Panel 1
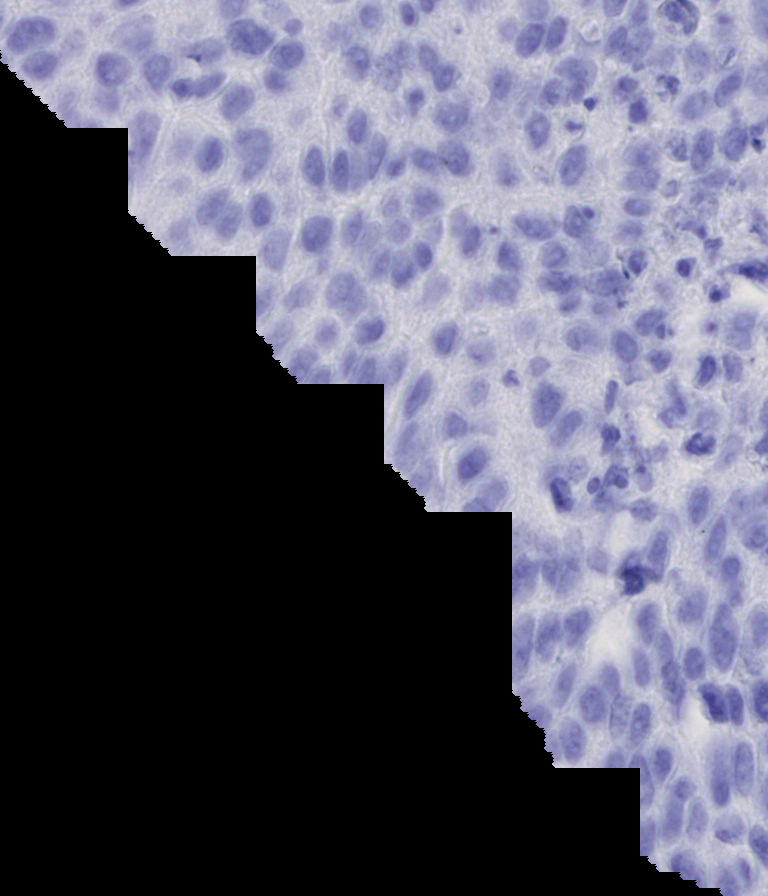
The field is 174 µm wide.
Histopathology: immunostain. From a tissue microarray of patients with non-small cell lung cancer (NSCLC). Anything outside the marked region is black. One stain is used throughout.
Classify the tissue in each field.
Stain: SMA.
Tumor tissue.
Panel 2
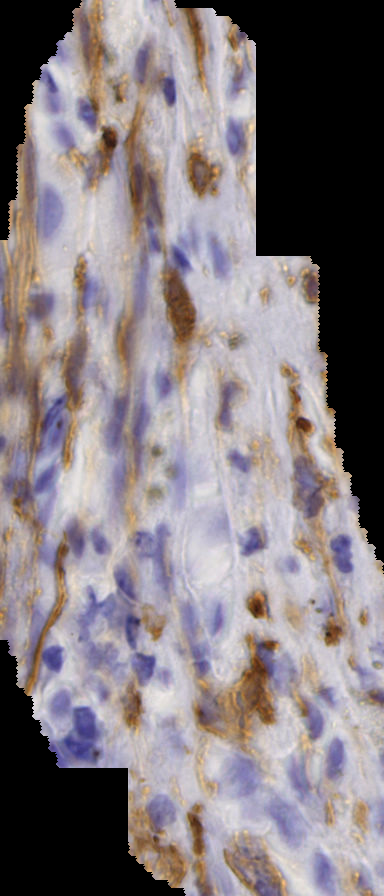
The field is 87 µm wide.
Stromal tissue.
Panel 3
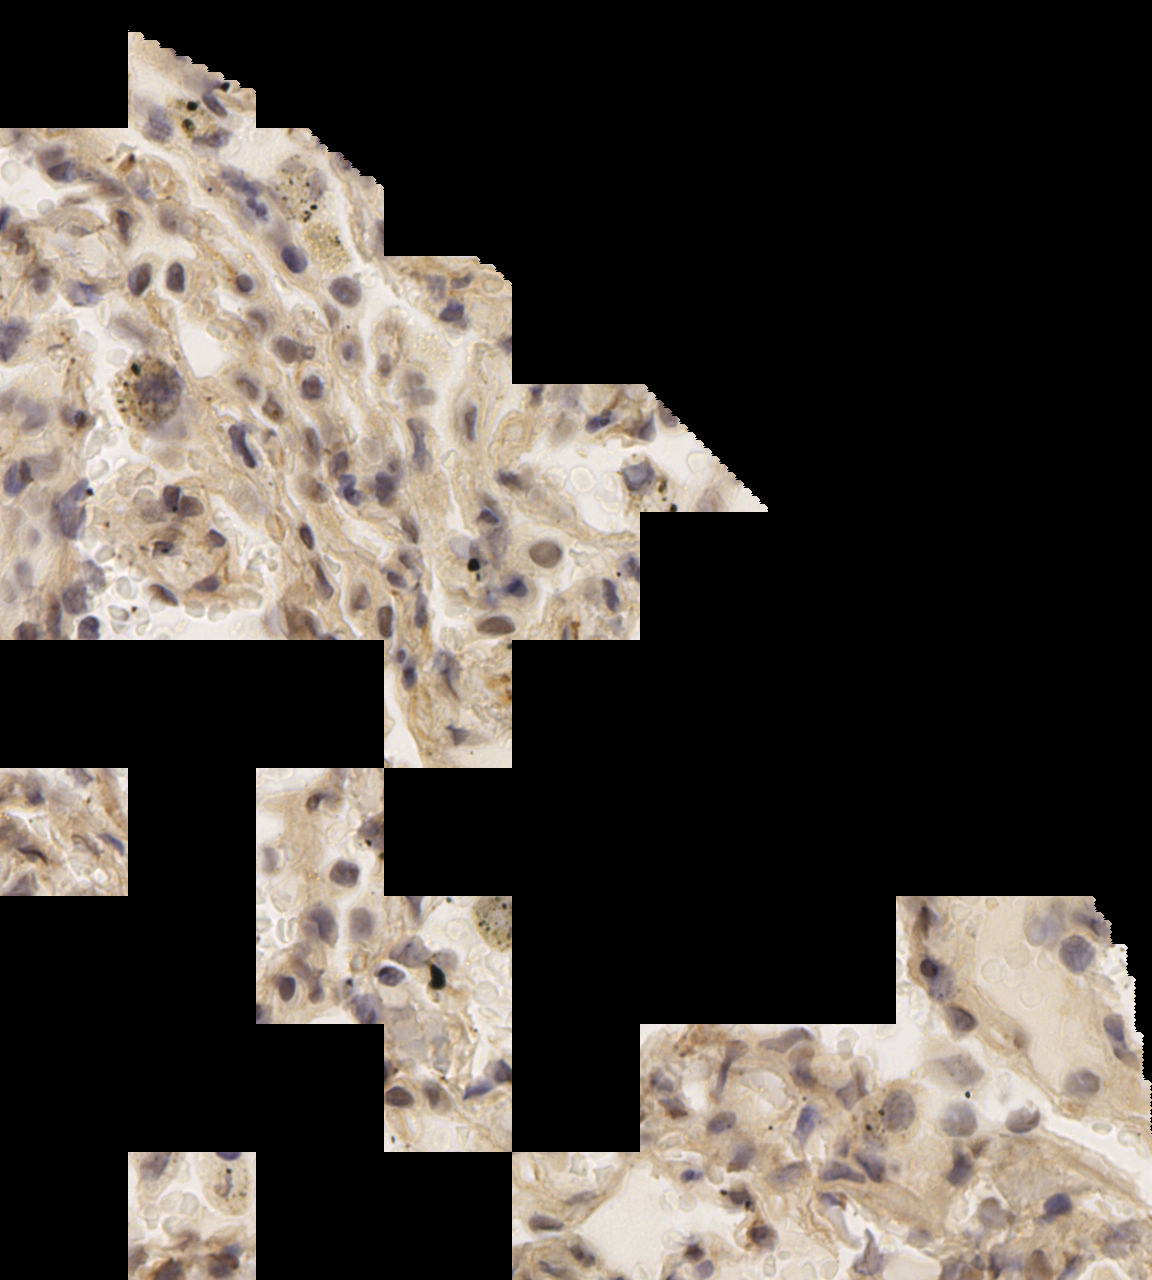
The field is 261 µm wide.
Alveoli.